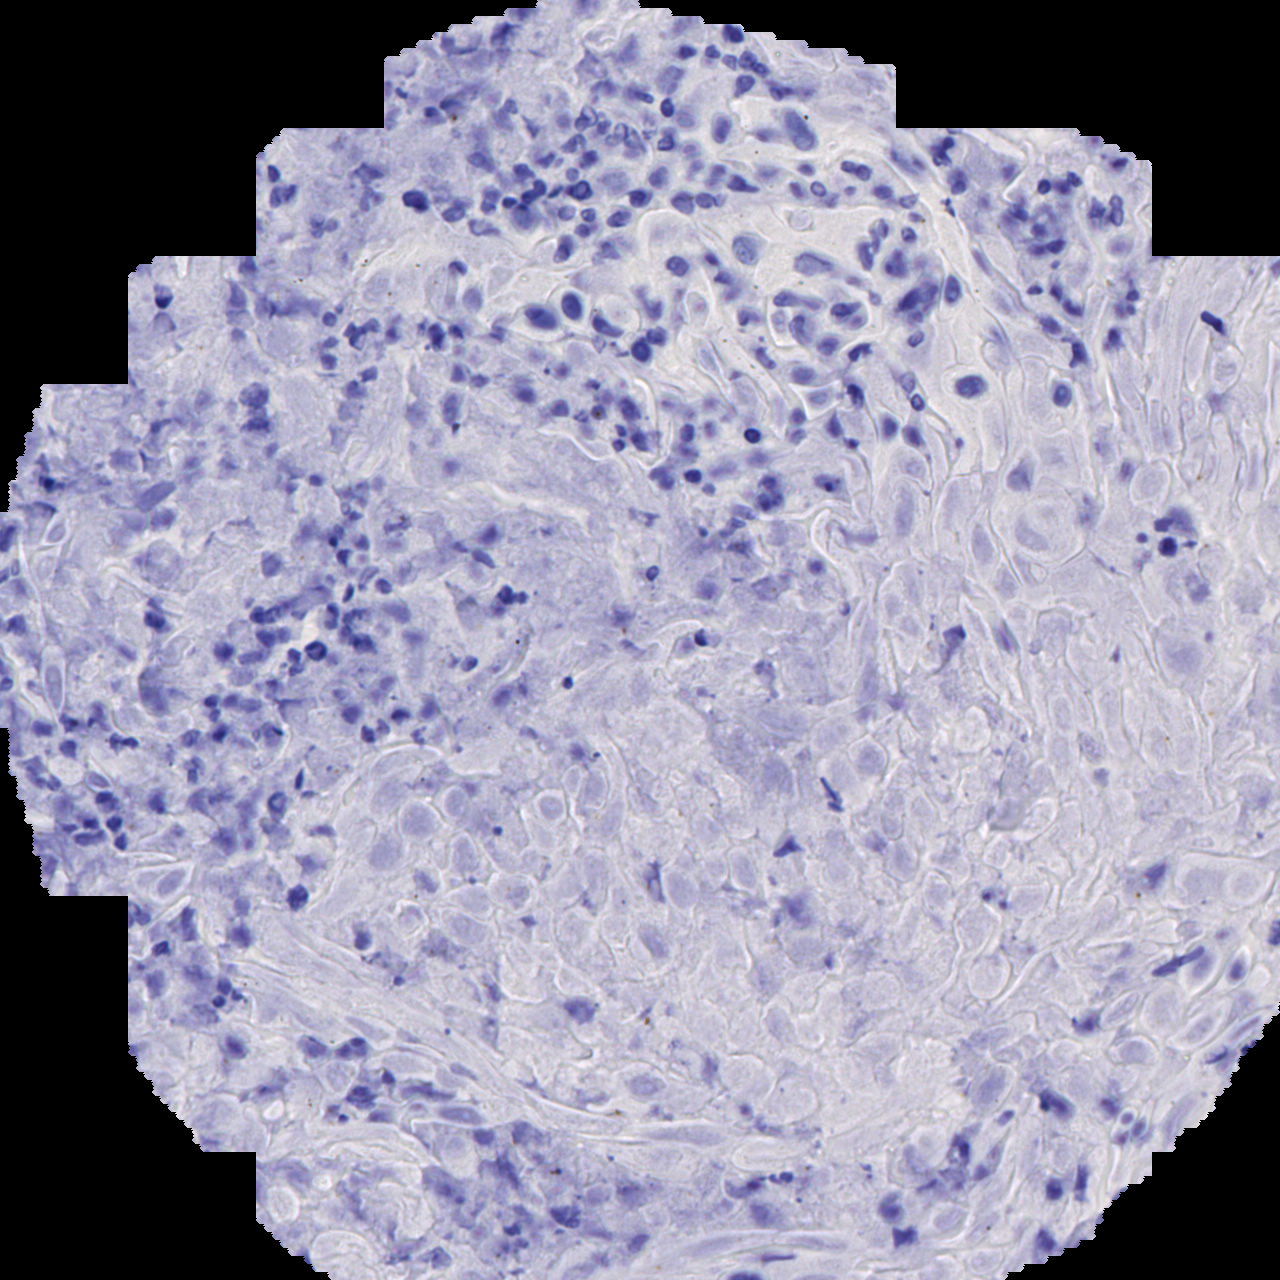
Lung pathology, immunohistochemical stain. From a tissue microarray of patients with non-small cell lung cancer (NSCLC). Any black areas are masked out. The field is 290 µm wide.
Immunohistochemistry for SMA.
Necrosis.